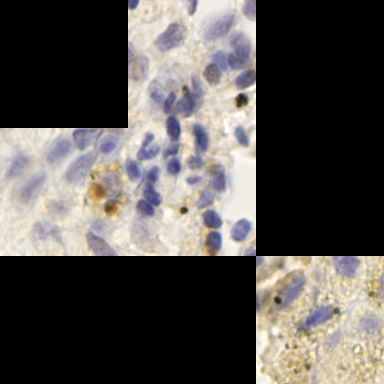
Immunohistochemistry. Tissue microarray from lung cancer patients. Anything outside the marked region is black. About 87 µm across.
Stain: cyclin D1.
{"tissue": "alveoli"}